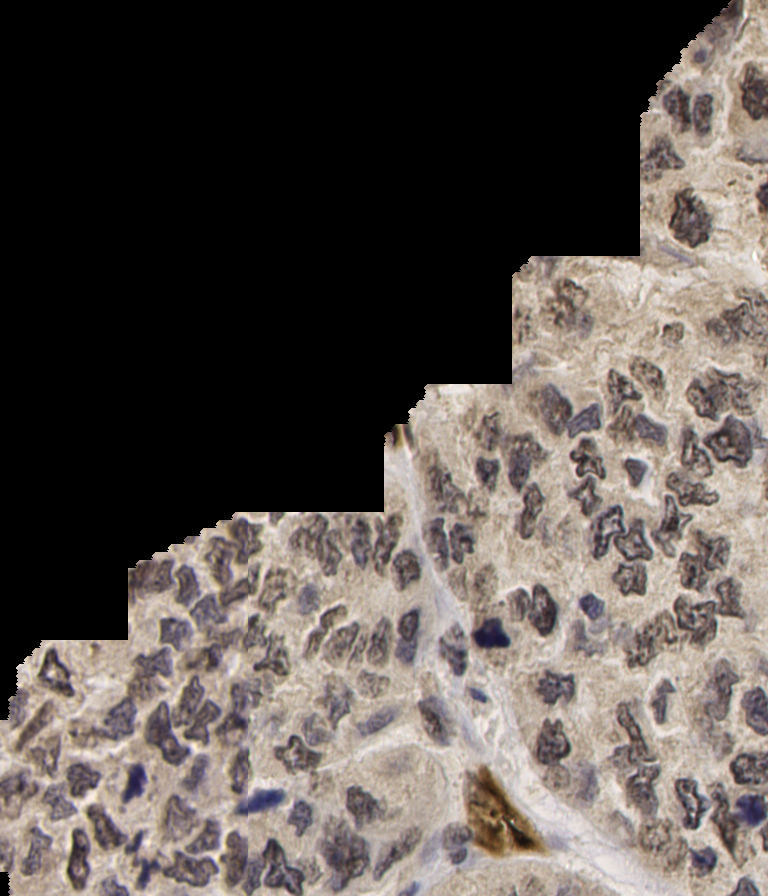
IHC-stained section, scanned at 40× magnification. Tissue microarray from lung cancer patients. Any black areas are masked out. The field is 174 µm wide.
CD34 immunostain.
This field shows tumor.